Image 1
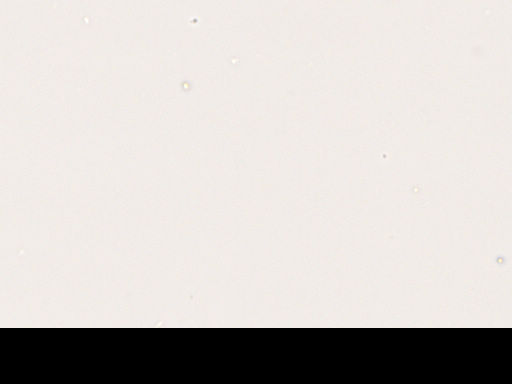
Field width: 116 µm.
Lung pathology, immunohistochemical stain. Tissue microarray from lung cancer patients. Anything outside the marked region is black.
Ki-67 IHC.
Tissue type: background.
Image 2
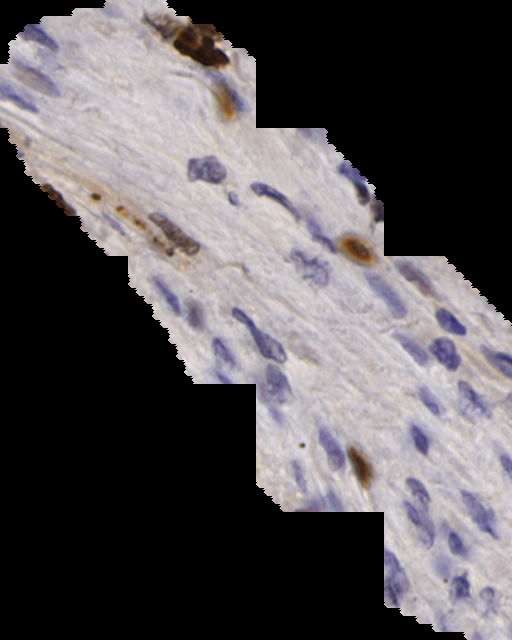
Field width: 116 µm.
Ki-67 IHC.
The field consists mainly of stromal tissue.
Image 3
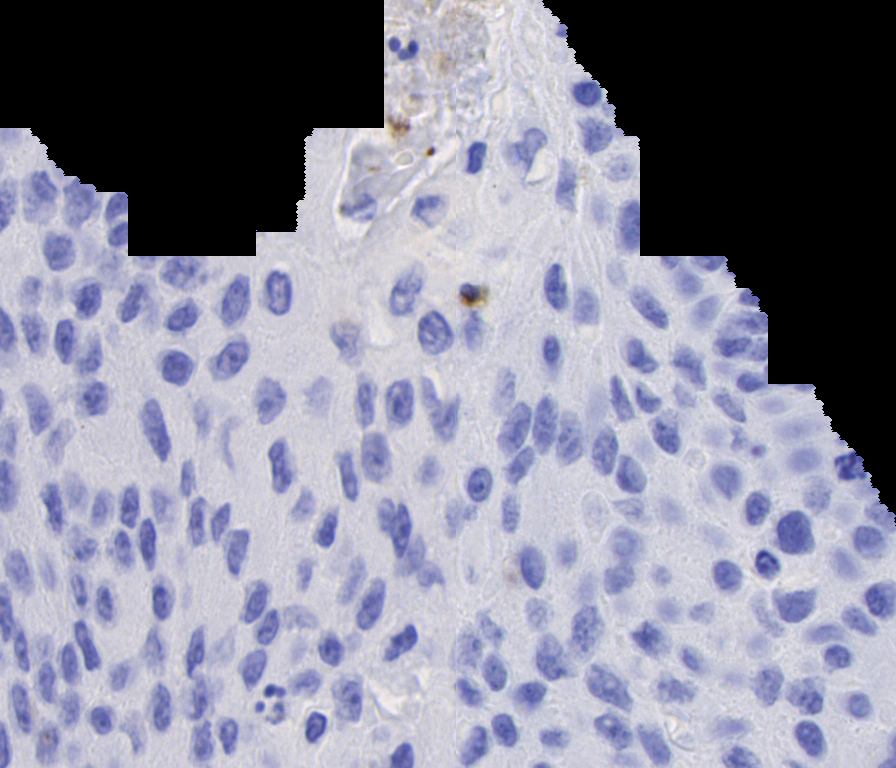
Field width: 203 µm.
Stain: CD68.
This field shows tumor cells.
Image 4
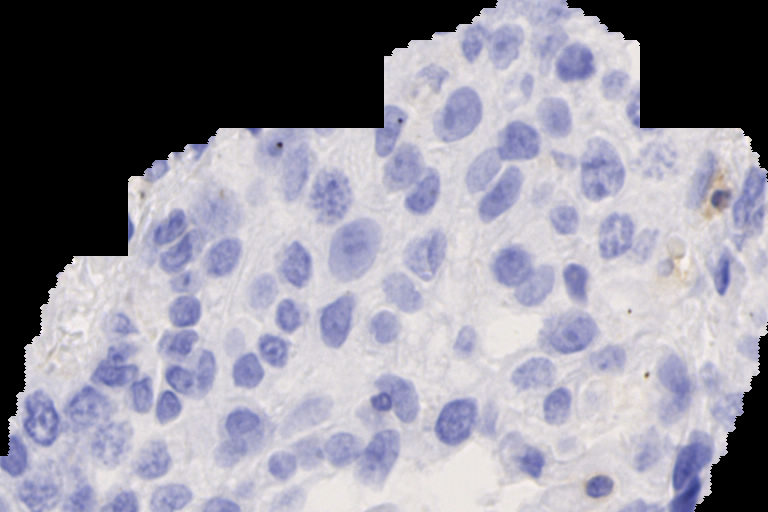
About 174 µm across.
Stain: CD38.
The region was marked as tumor cells.